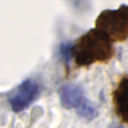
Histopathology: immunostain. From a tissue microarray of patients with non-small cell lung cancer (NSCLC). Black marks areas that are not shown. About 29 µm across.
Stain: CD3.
Predominantly alveoli.